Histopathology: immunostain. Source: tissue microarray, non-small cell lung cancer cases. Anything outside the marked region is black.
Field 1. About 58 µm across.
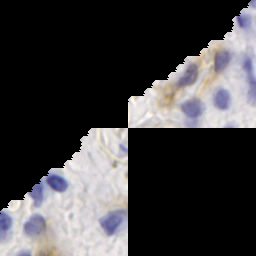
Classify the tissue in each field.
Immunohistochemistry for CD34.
Alveolar tissue.
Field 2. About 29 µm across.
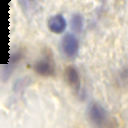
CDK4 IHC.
Alveolar tissue.
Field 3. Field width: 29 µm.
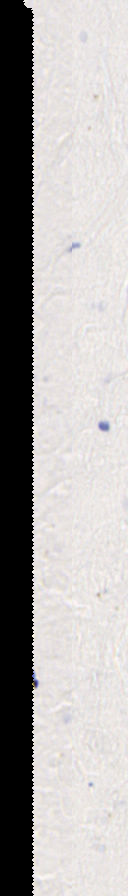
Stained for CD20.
Necrosis.